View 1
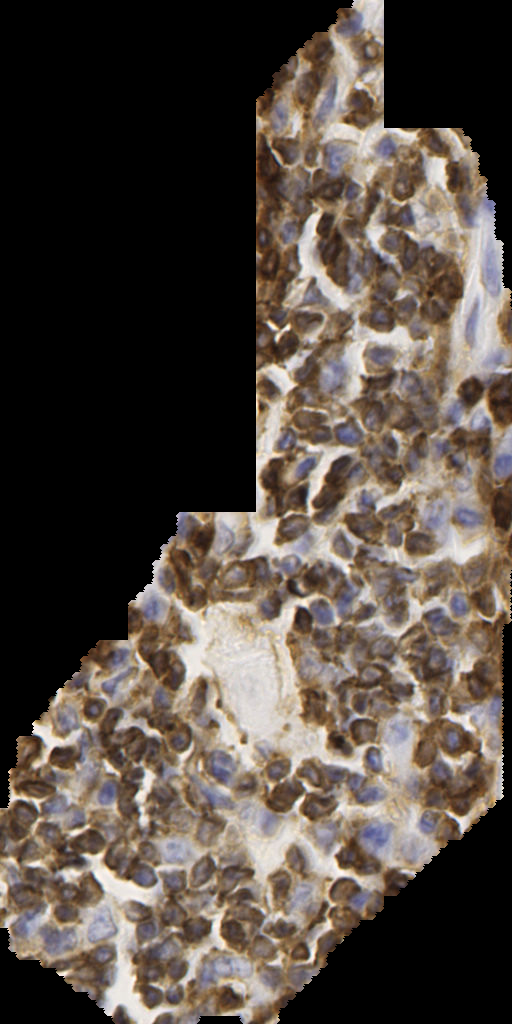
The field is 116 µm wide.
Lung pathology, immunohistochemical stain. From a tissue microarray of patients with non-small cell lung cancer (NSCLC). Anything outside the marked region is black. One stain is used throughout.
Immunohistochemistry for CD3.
This field shows immune cells.
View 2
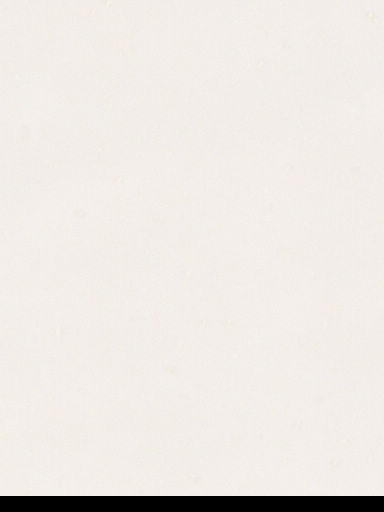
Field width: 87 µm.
Background.